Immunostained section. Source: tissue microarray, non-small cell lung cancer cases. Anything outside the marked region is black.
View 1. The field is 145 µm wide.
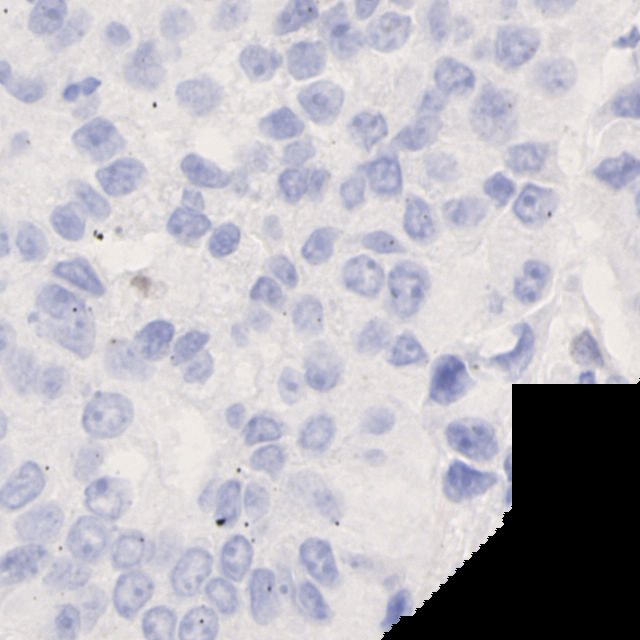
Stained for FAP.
Tumor tissue.
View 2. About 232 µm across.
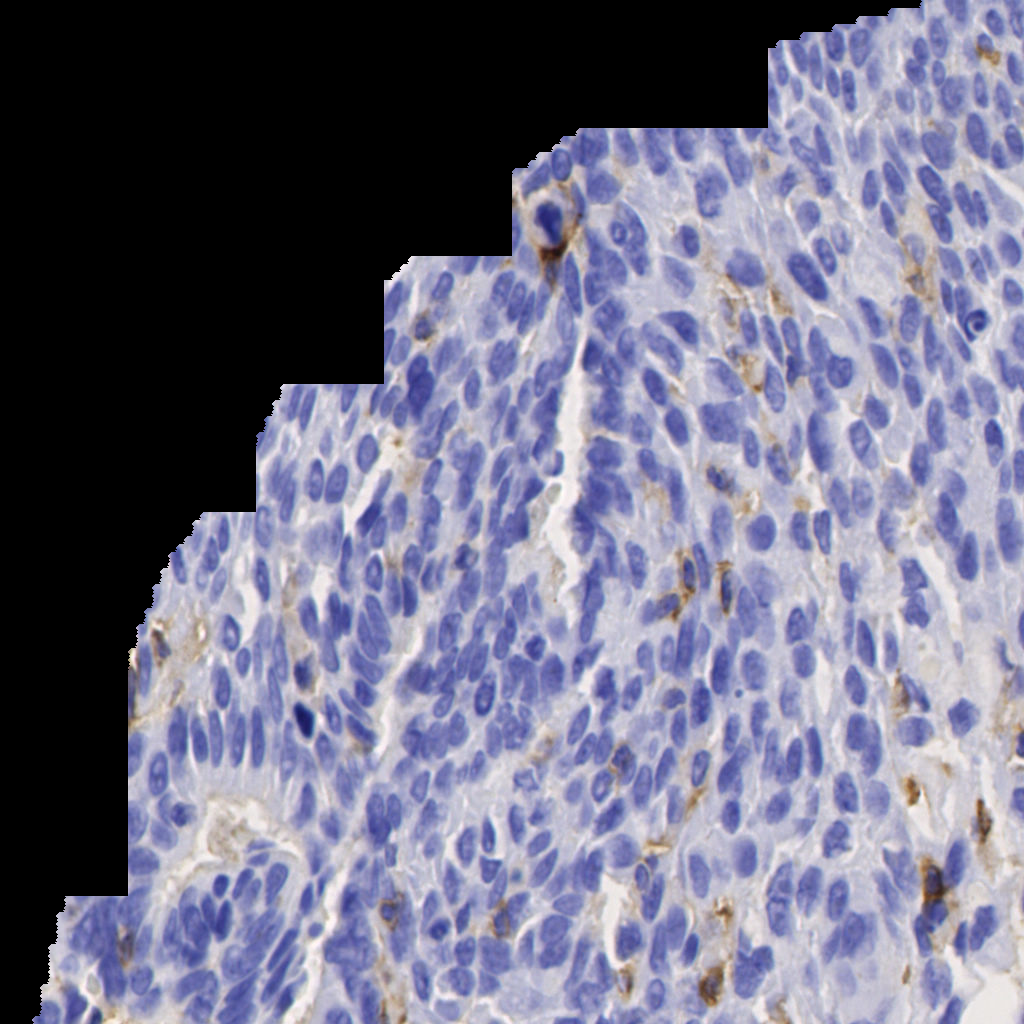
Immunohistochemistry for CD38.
Predominantly tumor tissue.